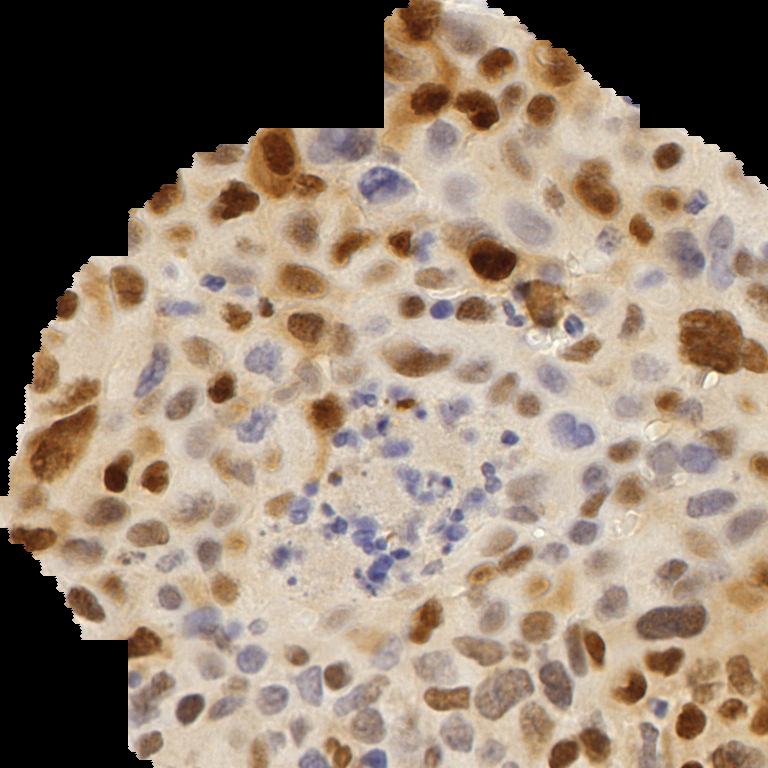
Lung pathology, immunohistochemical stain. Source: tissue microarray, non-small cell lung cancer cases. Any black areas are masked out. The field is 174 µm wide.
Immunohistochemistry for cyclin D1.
Predominantly tumor tissue.